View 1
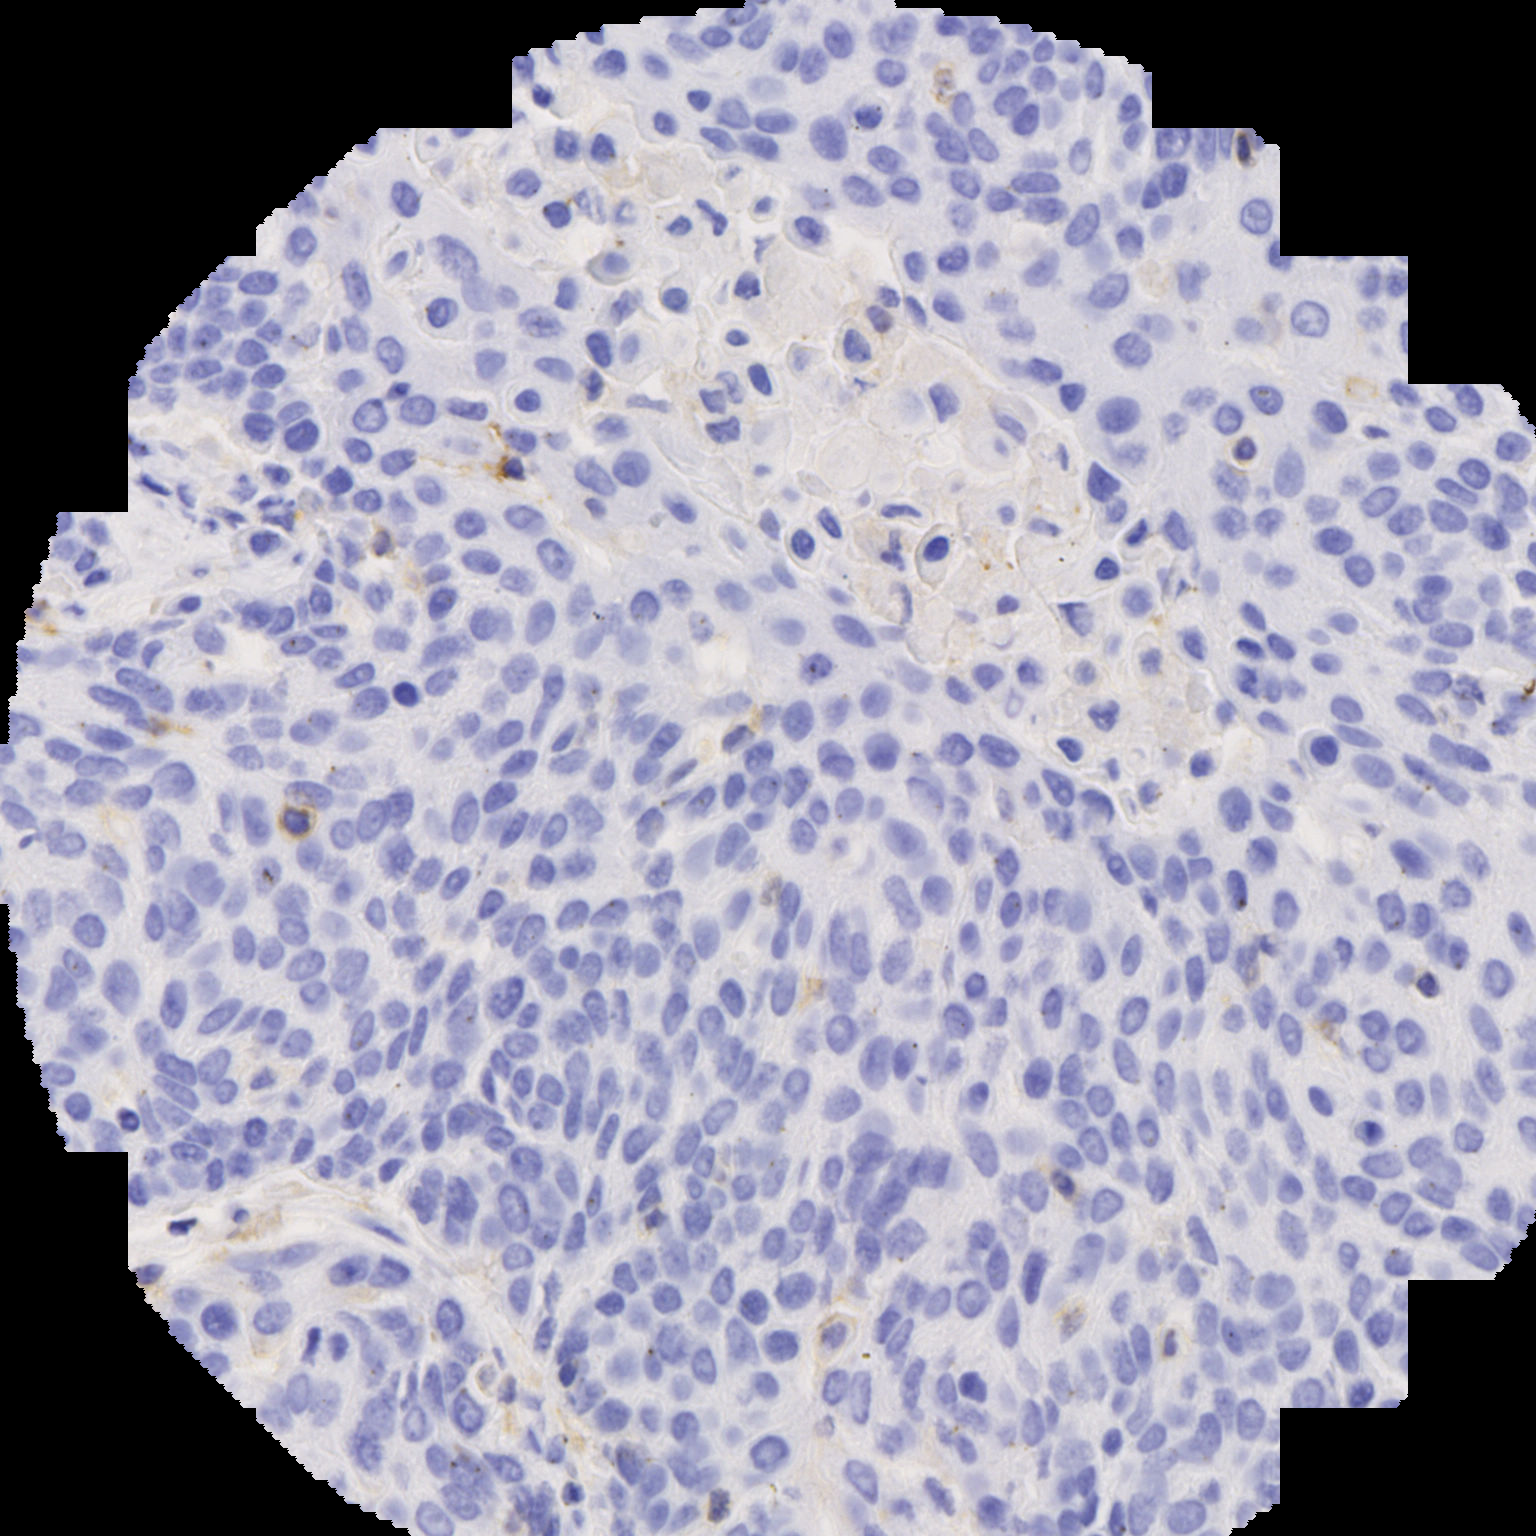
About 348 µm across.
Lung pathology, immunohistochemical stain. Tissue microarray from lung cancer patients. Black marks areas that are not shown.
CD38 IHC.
The field consists mainly of tumor tissue.
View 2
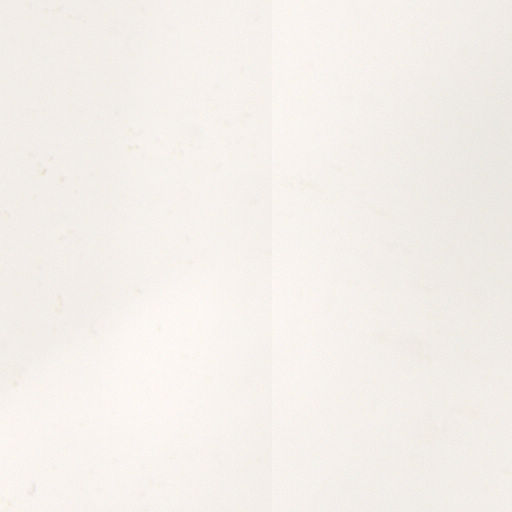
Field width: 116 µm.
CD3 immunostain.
Labeled "background".